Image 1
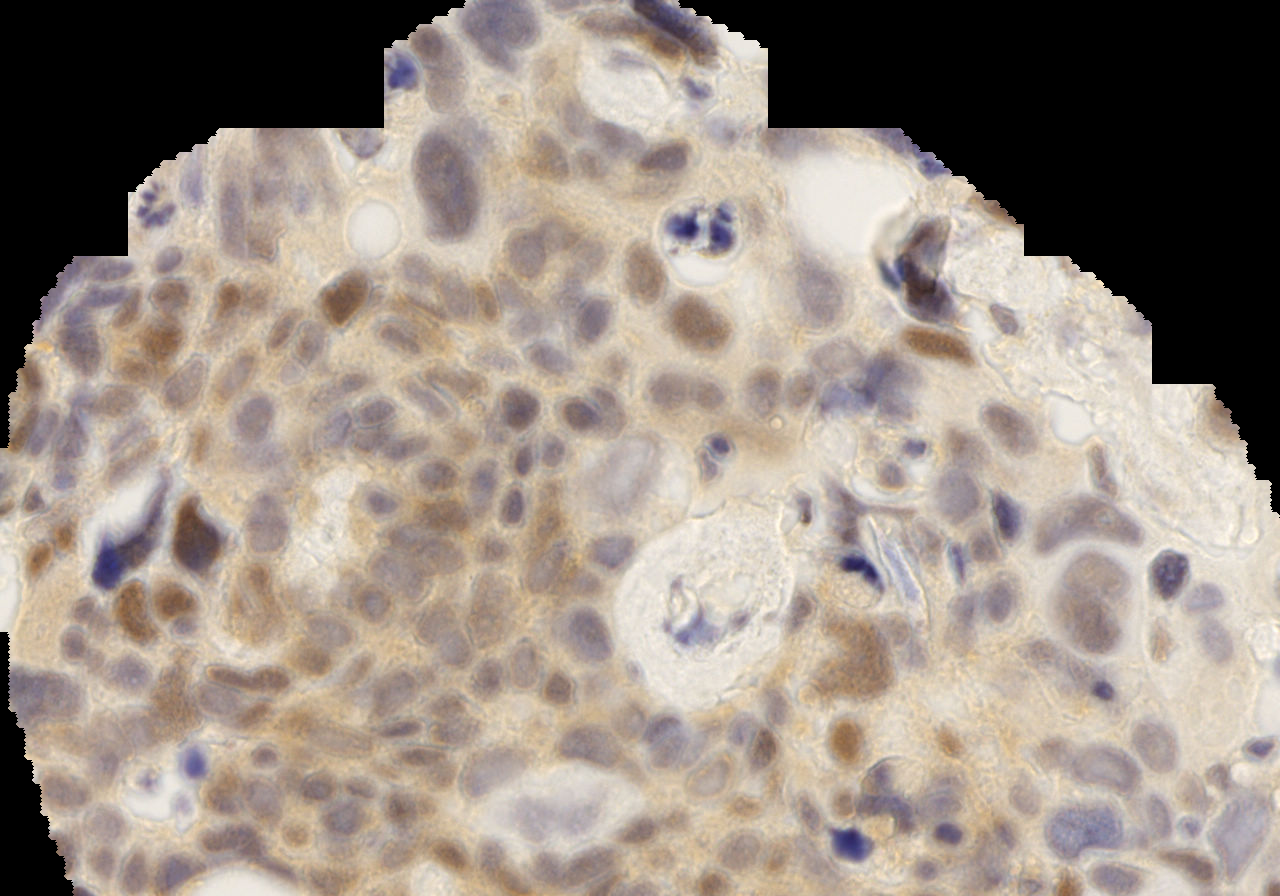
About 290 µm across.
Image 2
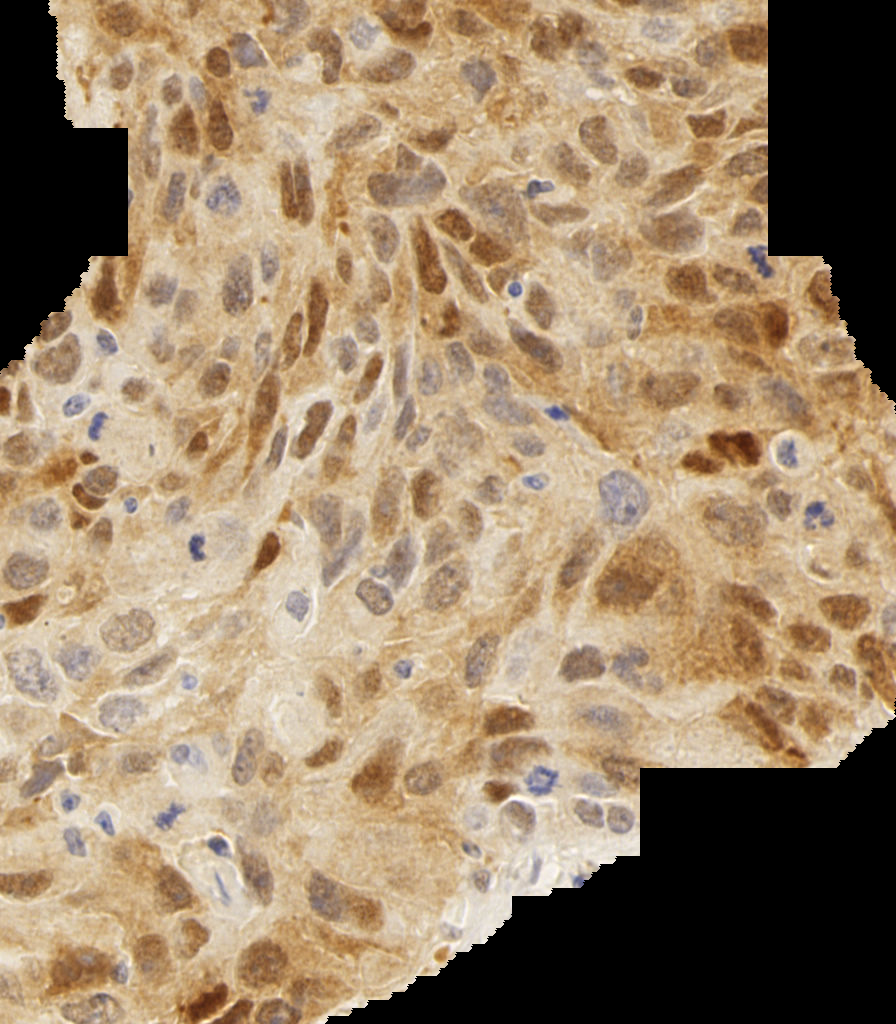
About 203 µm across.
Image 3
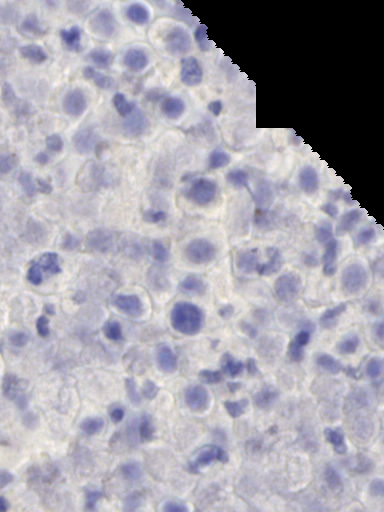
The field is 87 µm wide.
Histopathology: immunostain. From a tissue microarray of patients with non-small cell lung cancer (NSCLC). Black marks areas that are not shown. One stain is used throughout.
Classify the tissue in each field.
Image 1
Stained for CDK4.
Tumor tissue.
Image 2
Tumor tissue.
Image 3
Necrosis.